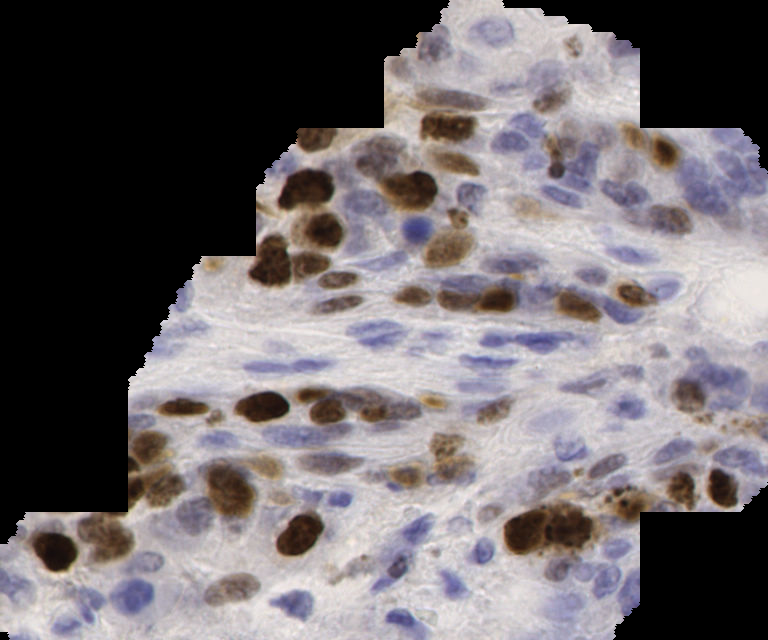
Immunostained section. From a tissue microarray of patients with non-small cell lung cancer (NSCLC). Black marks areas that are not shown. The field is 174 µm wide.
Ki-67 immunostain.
The region was marked as tumor.